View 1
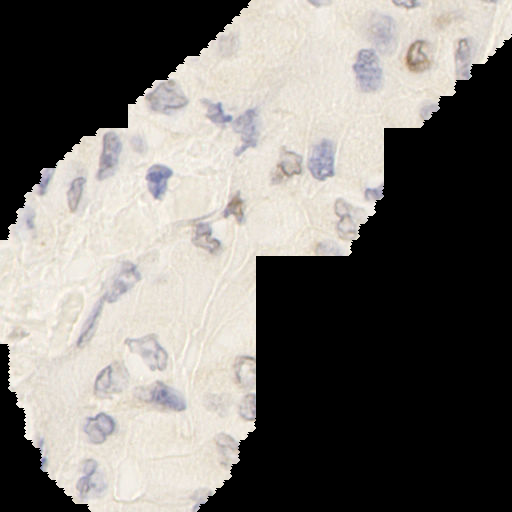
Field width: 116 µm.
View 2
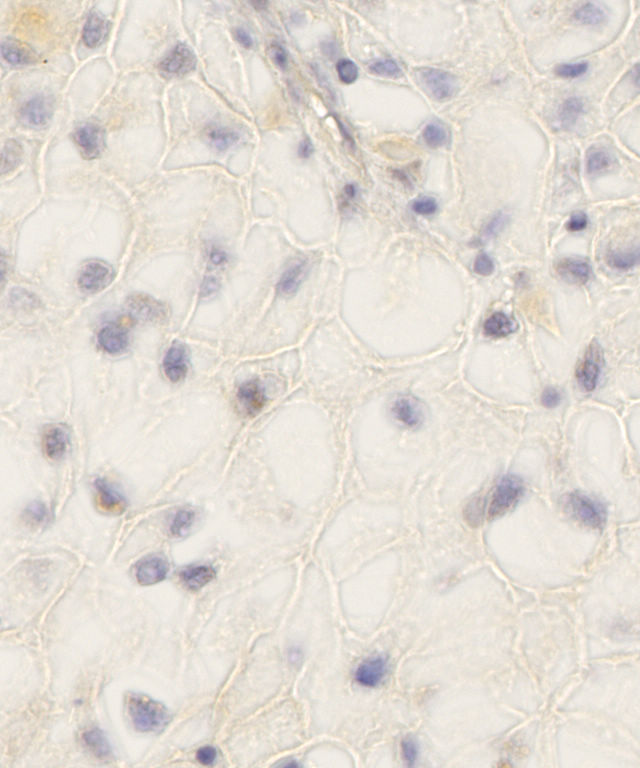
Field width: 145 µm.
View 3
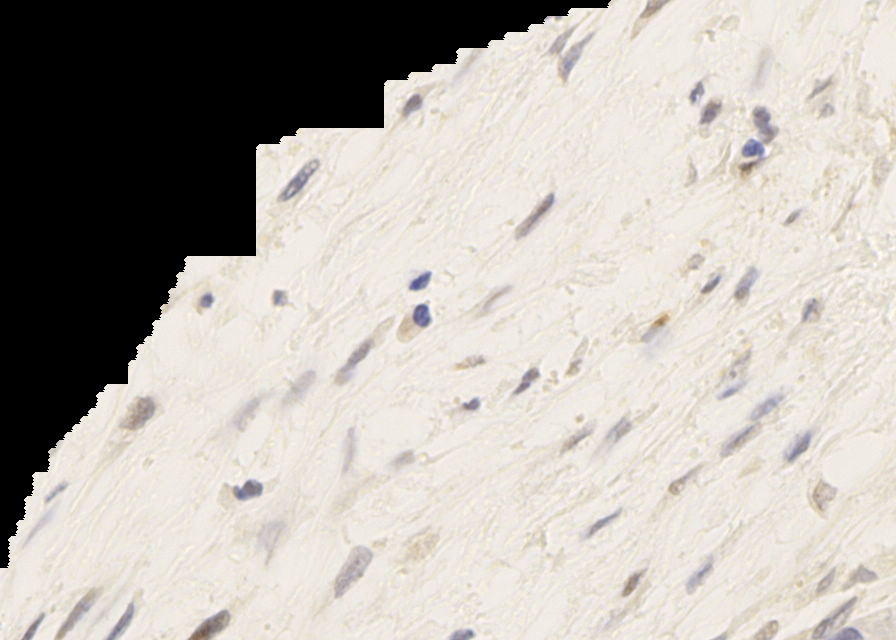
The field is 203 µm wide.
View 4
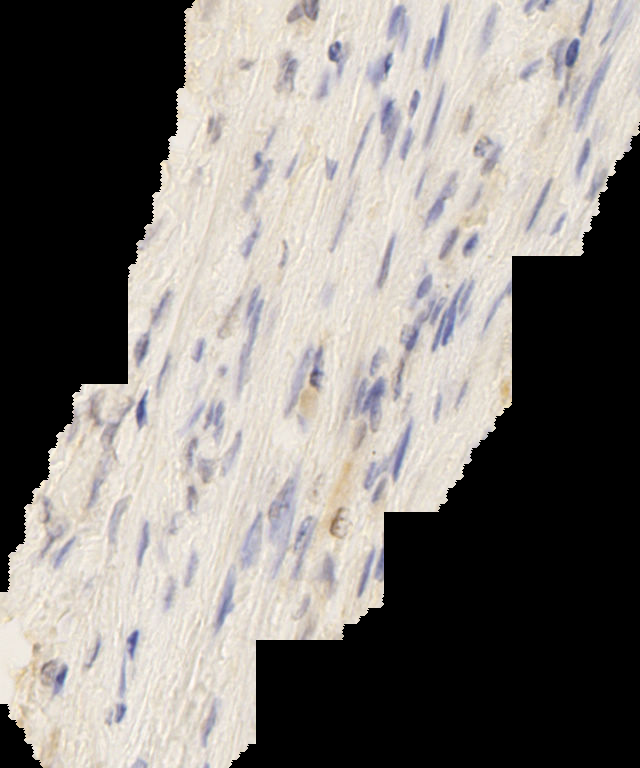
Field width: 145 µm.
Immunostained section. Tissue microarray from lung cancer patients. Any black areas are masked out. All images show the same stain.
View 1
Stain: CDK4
Tissue: tumor
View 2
Tissue: tumor
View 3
Tissue: stroma
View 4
Tissue: stroma